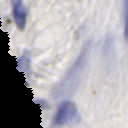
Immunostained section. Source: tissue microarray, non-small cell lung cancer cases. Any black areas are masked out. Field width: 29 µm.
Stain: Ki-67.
Predominantly stromal tissue.